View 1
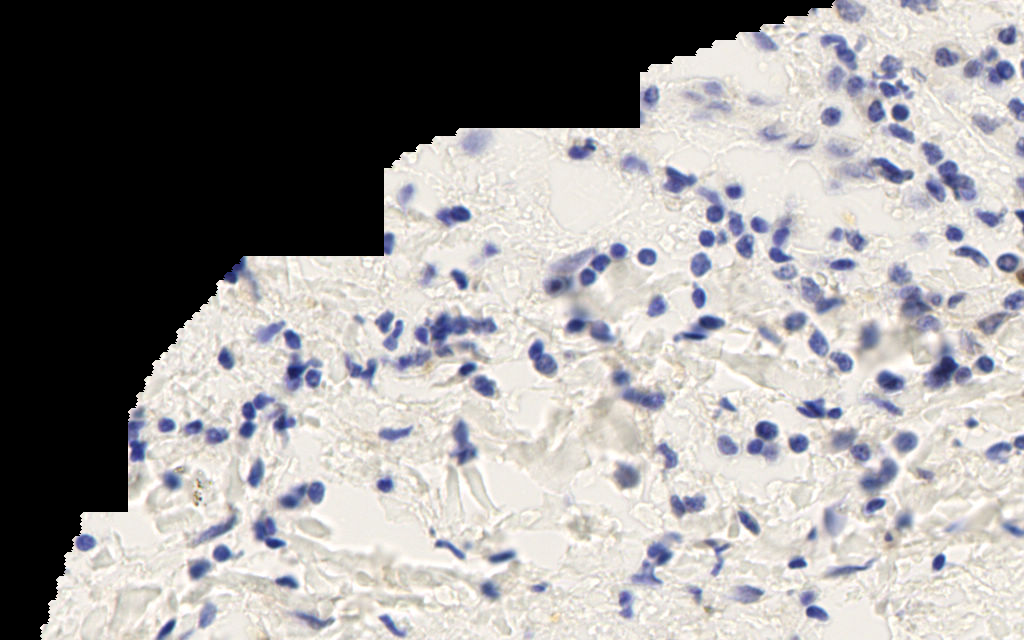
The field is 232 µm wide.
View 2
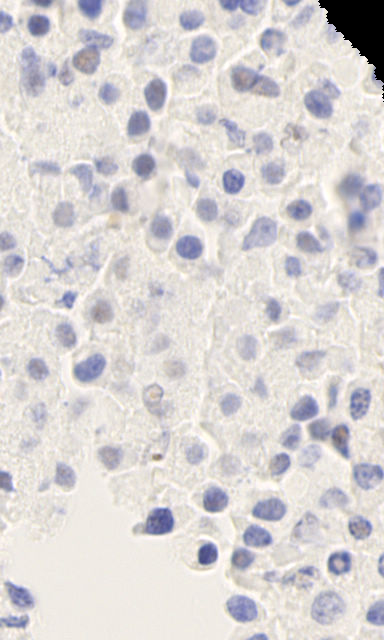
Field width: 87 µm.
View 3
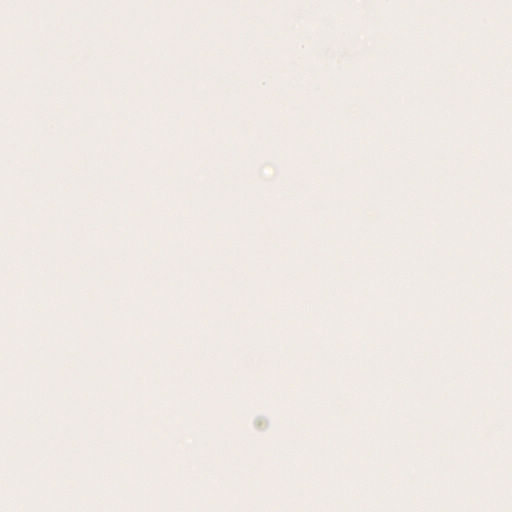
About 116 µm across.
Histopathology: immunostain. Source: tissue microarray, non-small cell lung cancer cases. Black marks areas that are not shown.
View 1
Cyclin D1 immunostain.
The region was marked as stromal tissue.
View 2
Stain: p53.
Tissue type: stromal tissue.
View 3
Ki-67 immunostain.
Tissue type: background.